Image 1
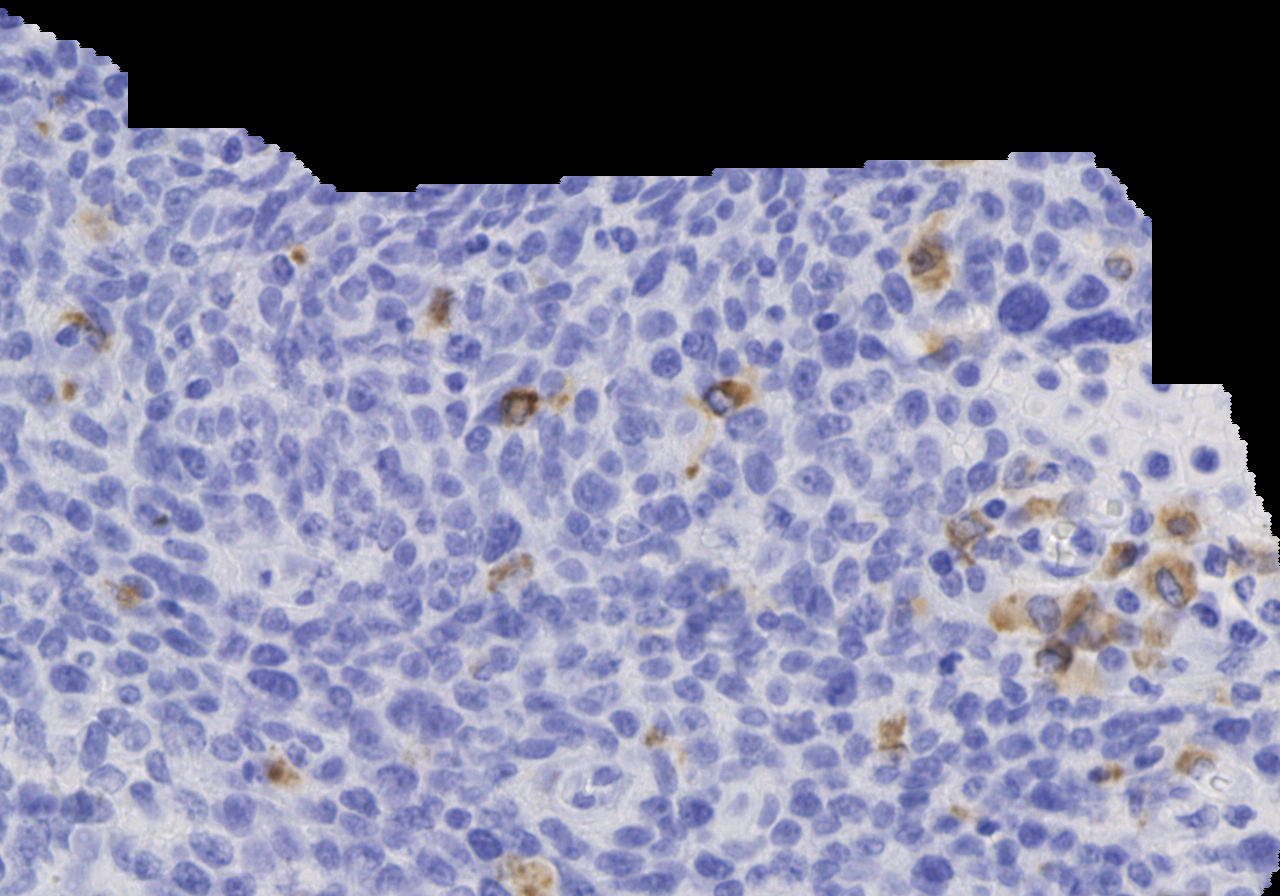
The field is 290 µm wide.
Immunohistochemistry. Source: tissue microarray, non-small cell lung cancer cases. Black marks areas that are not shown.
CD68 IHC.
Tumor tissue.
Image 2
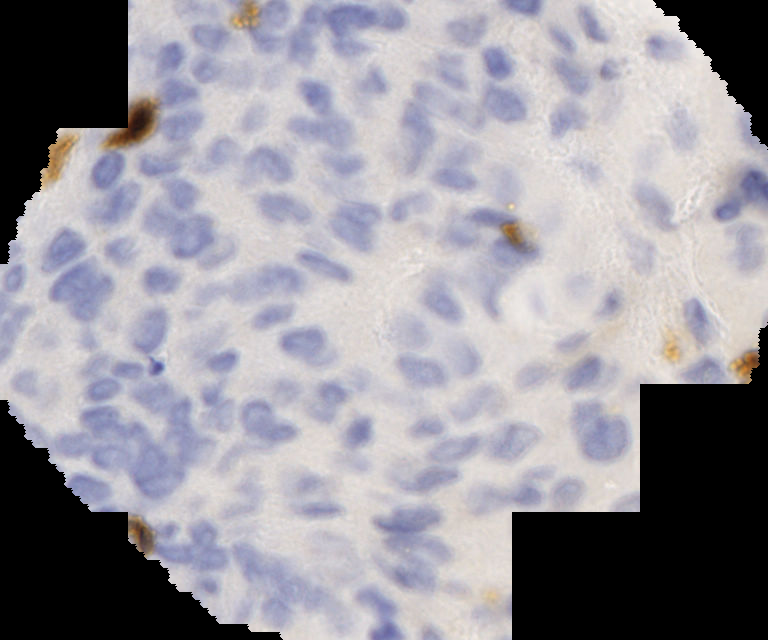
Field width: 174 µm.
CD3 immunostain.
The field consists mainly of tumor tissue.
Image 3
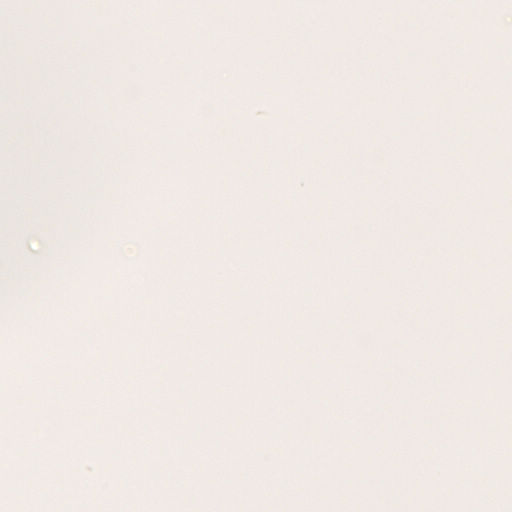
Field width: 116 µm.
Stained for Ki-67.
Tissue type: background.
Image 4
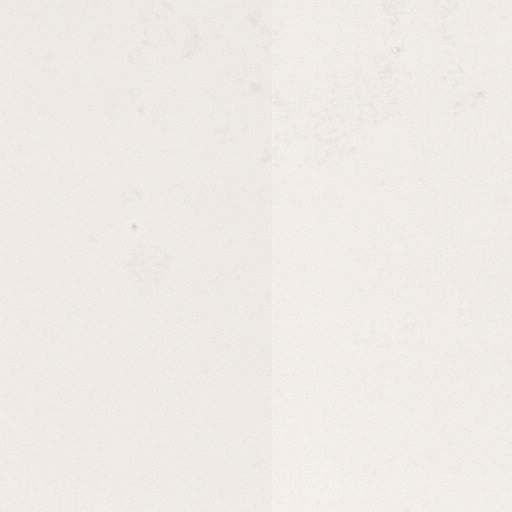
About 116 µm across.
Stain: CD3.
Labeled "background".